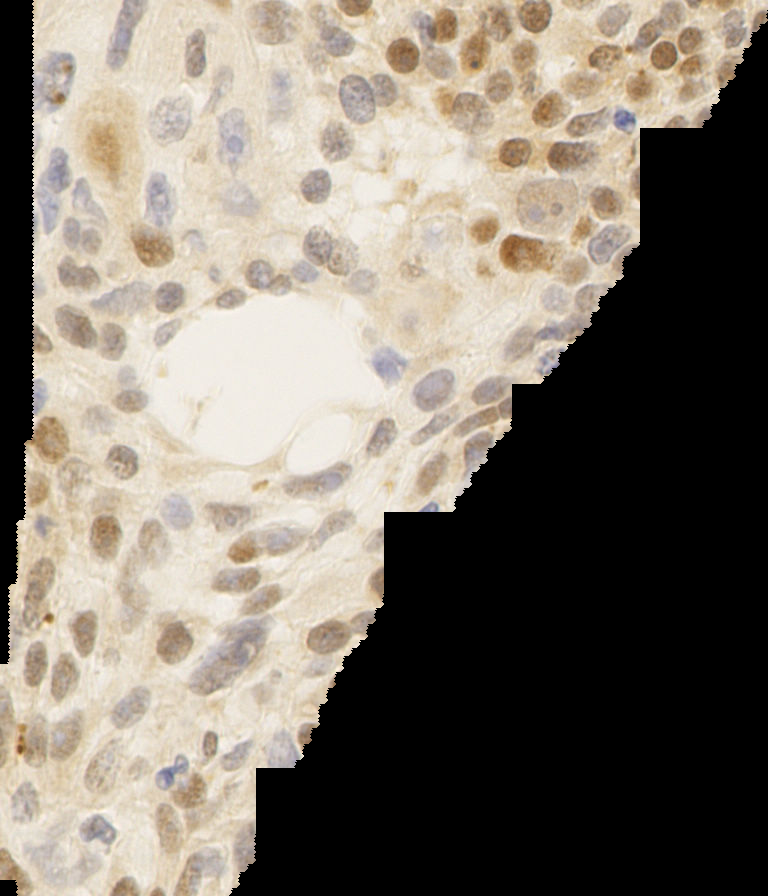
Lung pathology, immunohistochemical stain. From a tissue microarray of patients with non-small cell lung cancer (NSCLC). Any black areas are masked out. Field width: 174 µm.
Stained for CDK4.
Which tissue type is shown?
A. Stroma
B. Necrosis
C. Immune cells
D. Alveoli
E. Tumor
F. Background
E. Tumor